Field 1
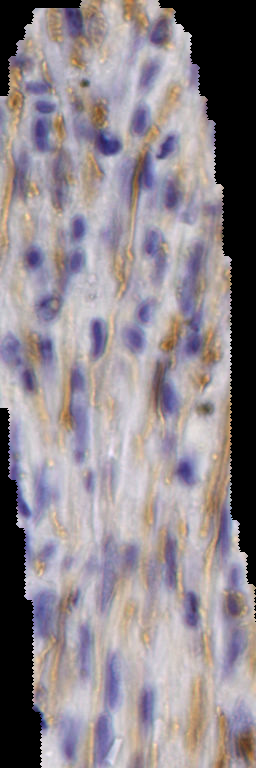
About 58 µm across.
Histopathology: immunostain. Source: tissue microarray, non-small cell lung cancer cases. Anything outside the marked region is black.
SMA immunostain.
Predominantly stroma.
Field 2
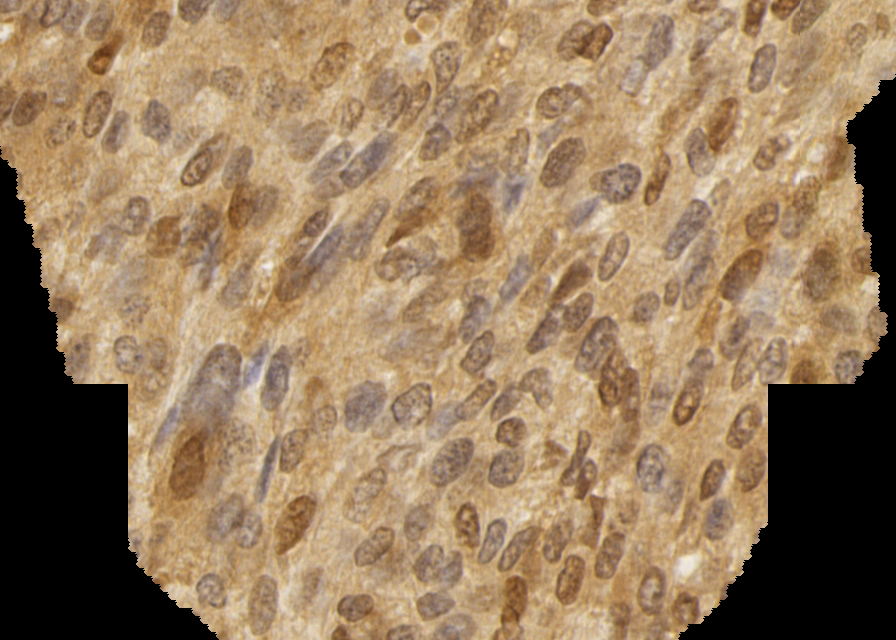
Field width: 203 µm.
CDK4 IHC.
Tissue type: tumor cells.
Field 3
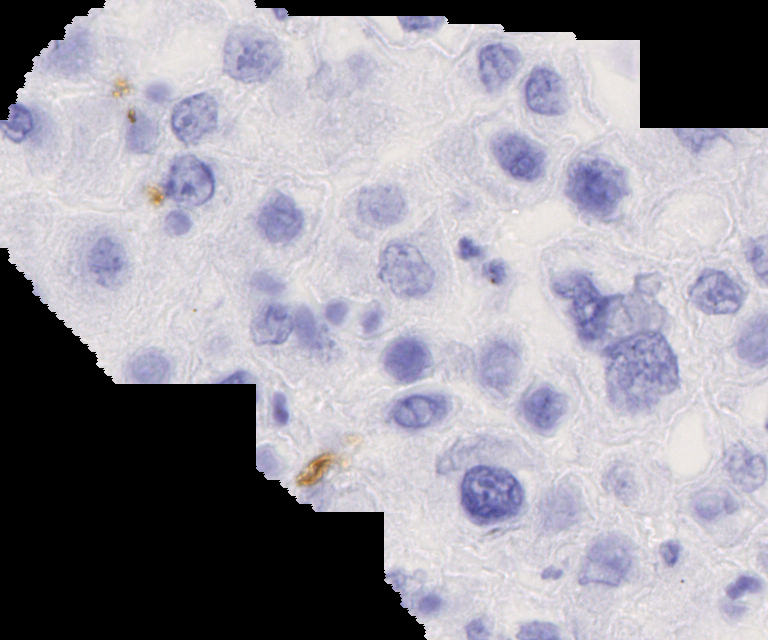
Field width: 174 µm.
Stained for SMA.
The field consists mainly of tumor cells.
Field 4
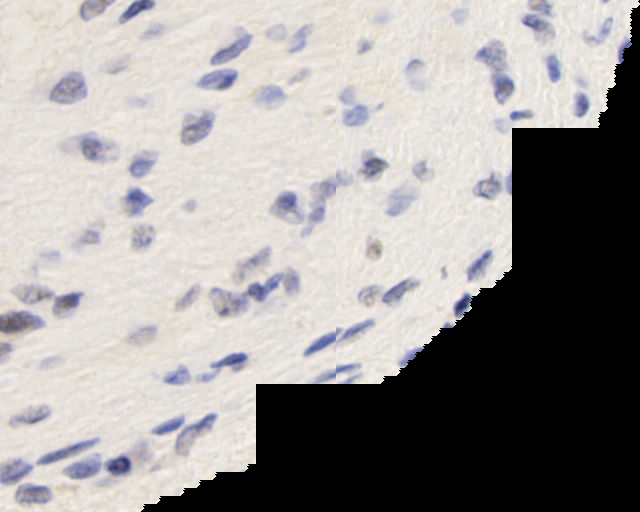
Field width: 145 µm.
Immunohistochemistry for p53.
The field consists mainly of stroma.
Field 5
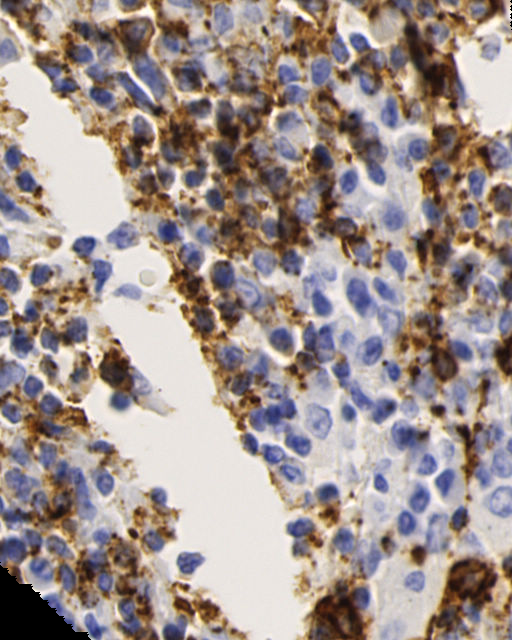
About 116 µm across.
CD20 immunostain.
This field shows immune cells.
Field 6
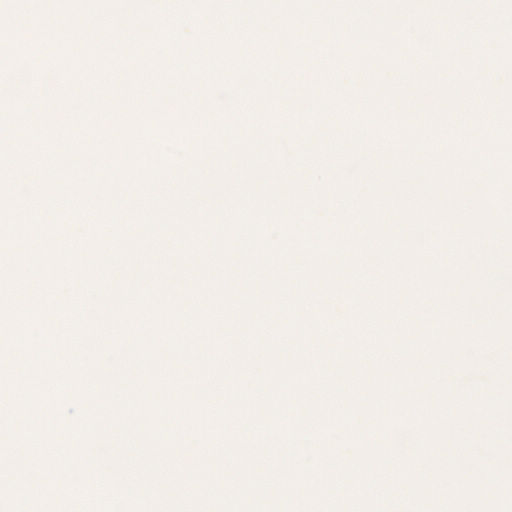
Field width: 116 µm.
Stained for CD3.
Tissue type: background.